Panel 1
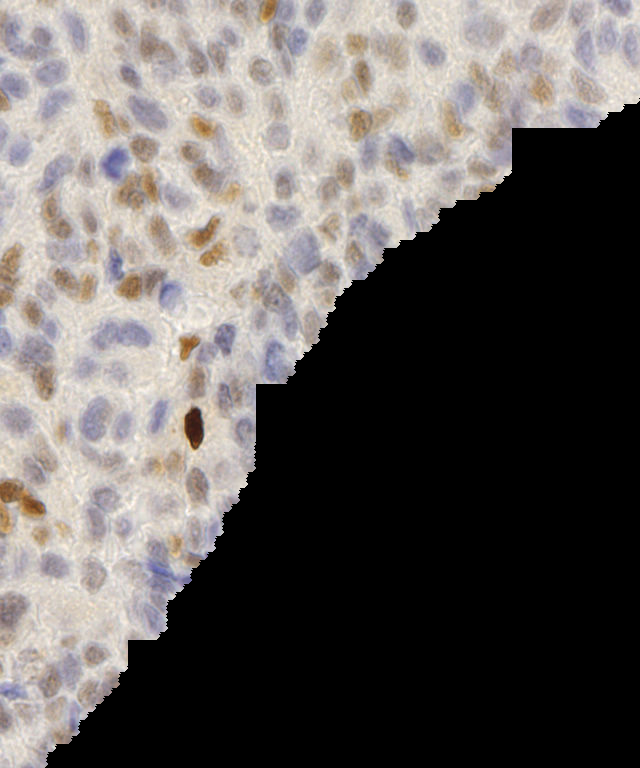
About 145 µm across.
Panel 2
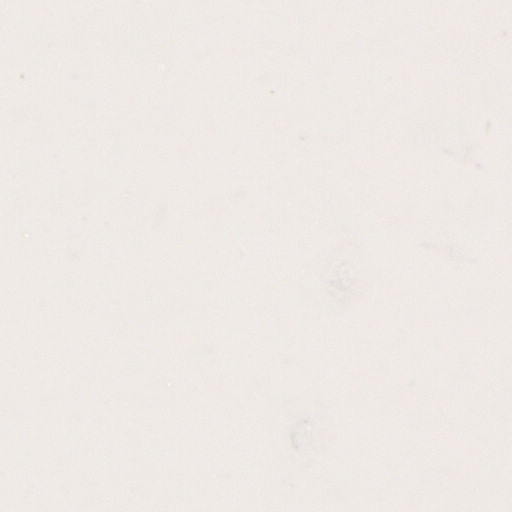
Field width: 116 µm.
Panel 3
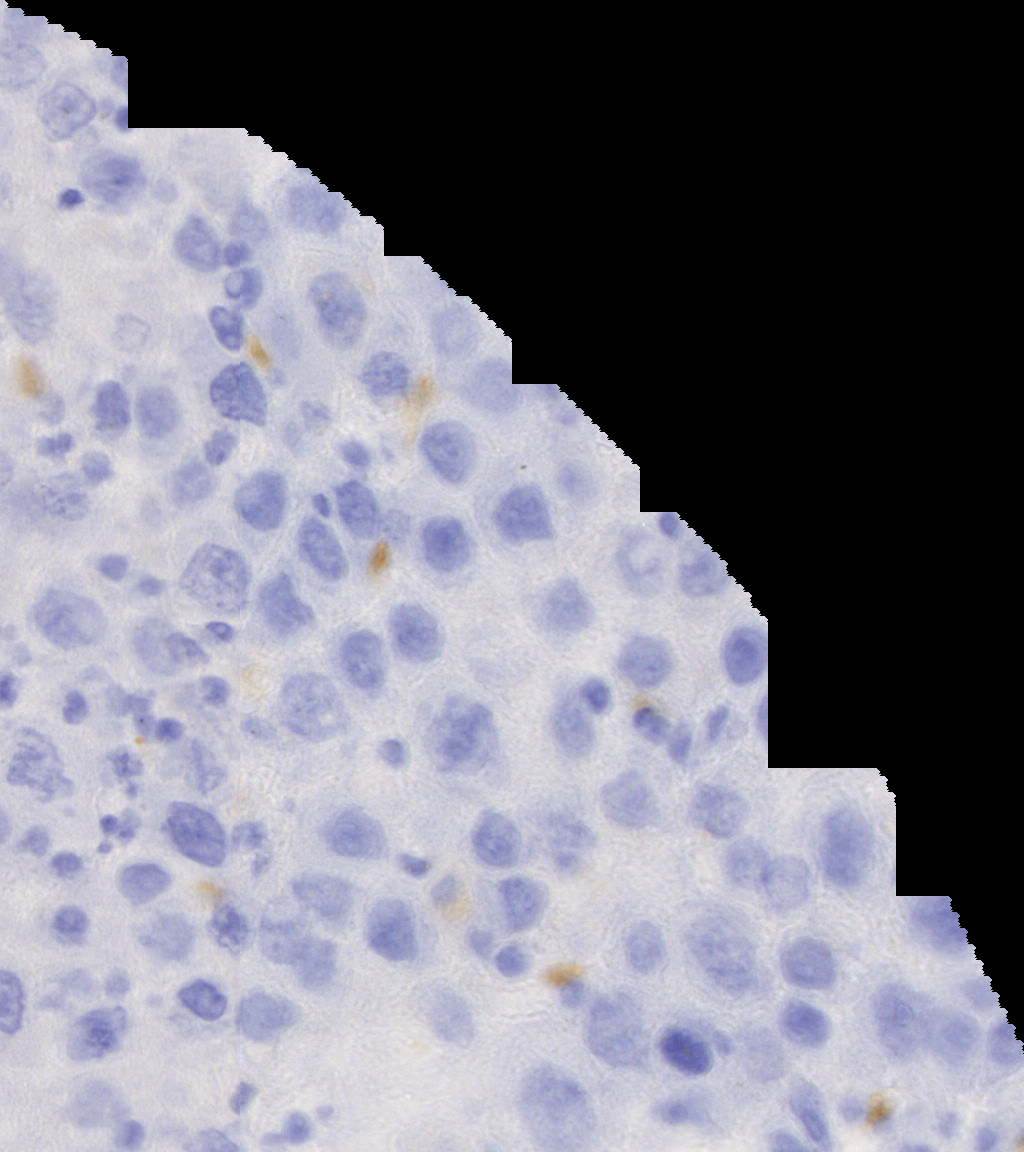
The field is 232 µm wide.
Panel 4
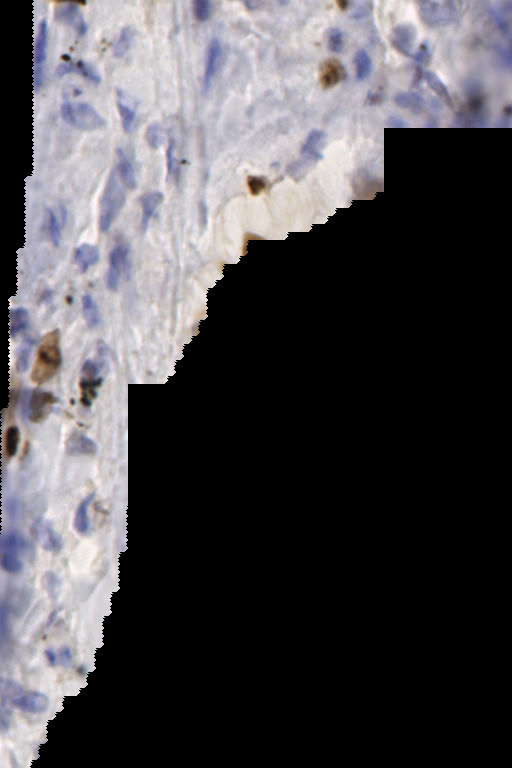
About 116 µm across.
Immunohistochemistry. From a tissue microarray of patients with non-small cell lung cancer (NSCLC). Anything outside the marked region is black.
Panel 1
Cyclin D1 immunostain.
{"tissue": "tumor"}
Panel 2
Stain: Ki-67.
{"tissue": "background"}
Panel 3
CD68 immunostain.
{"tissue": "tumor"}
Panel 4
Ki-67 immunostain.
{"tissue": "stroma"}